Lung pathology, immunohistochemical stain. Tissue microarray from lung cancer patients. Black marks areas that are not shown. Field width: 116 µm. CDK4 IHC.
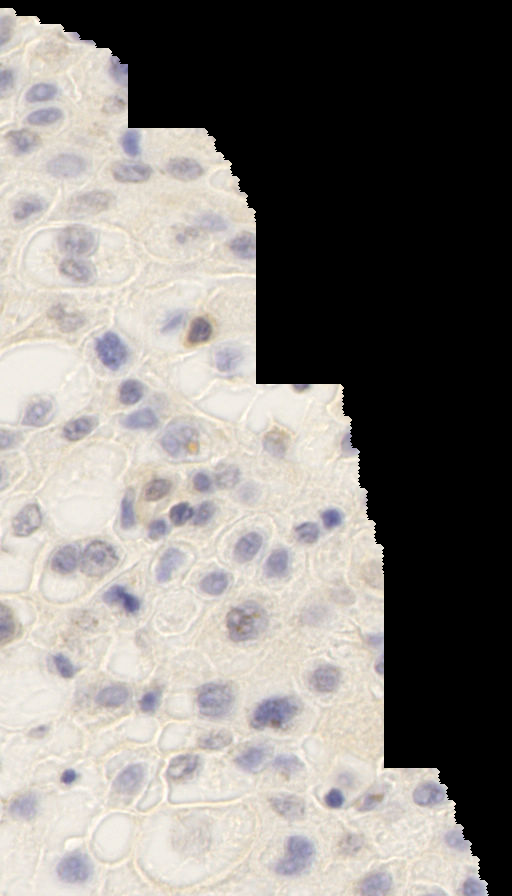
{"tissue": "tumor"}